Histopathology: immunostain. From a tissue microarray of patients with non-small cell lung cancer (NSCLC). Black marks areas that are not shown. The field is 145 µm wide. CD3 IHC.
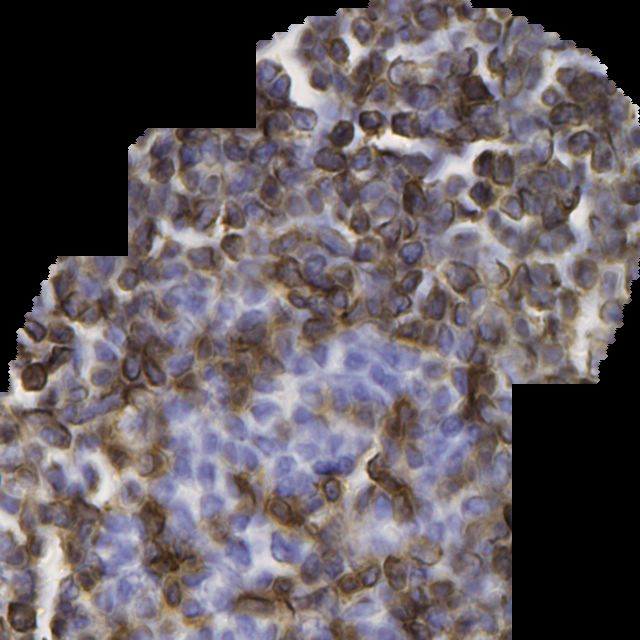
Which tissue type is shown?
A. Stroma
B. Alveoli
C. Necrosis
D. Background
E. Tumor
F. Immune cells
F. Immune cells